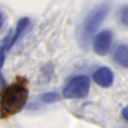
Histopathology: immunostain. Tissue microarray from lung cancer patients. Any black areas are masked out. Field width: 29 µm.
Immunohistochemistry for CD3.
The region was marked as alveolar tissue.